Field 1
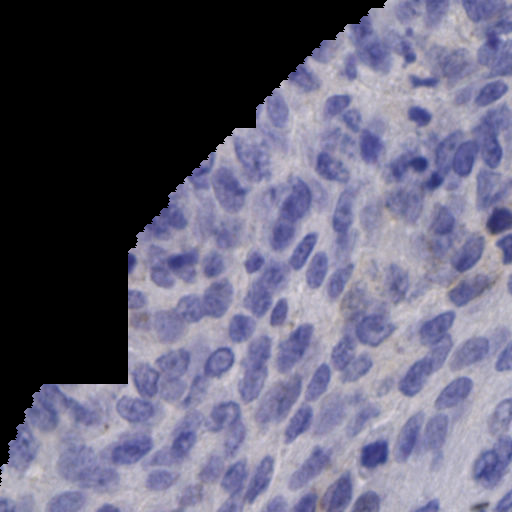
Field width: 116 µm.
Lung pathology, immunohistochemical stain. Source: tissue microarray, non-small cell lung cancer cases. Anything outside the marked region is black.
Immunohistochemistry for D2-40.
{"tissue": "tumor"}
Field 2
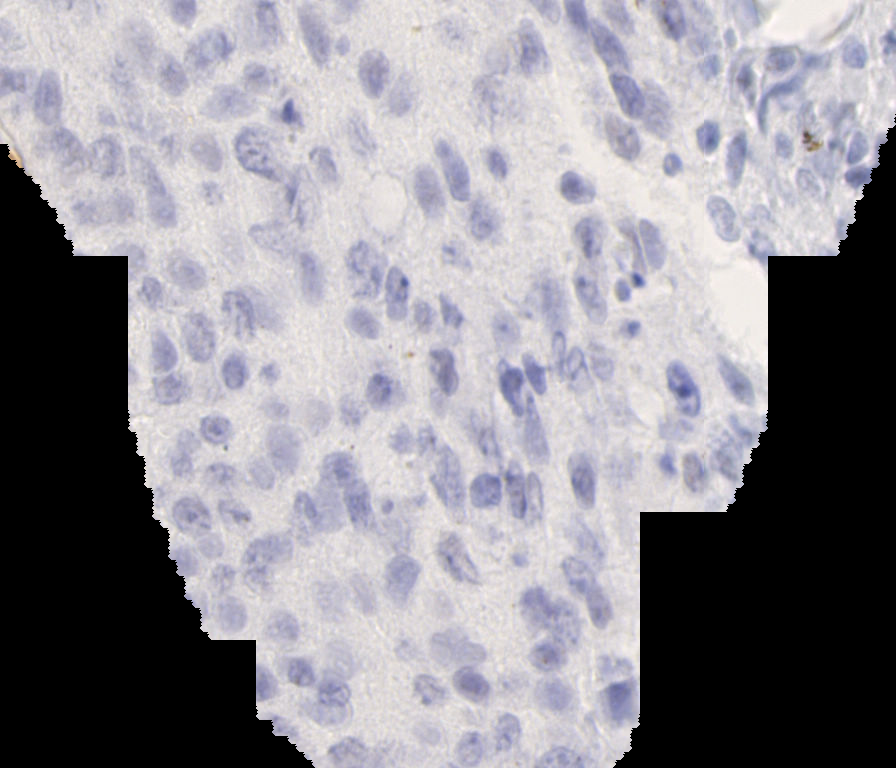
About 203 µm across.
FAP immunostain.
{"tissue": "tumor"}
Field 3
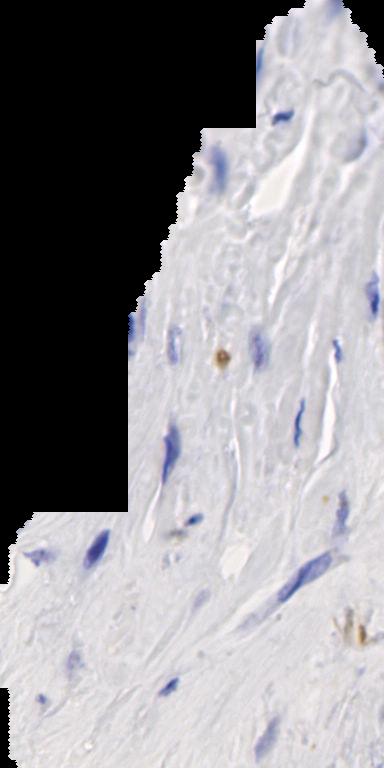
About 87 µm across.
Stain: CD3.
{"tissue": "stroma"}
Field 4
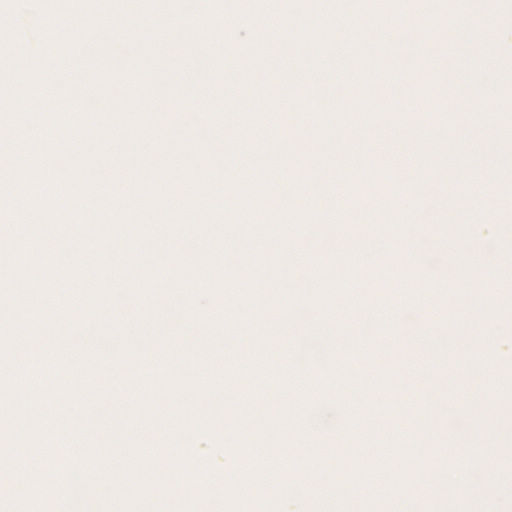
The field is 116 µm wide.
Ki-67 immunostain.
{"tissue": "background"}
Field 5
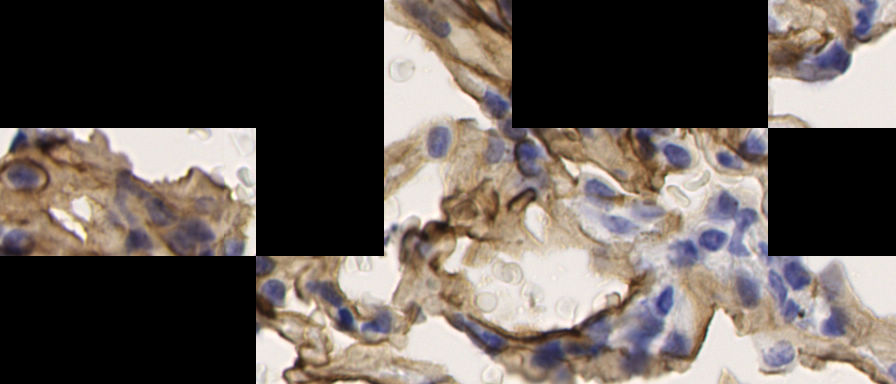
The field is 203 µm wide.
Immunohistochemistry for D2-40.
{"tissue": "alveoli"}
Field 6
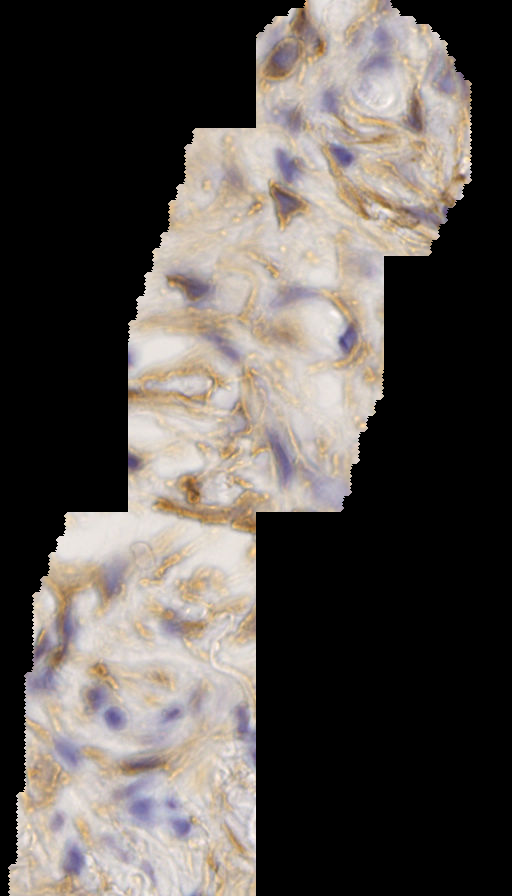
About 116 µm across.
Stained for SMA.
{"tissue": "stroma"}